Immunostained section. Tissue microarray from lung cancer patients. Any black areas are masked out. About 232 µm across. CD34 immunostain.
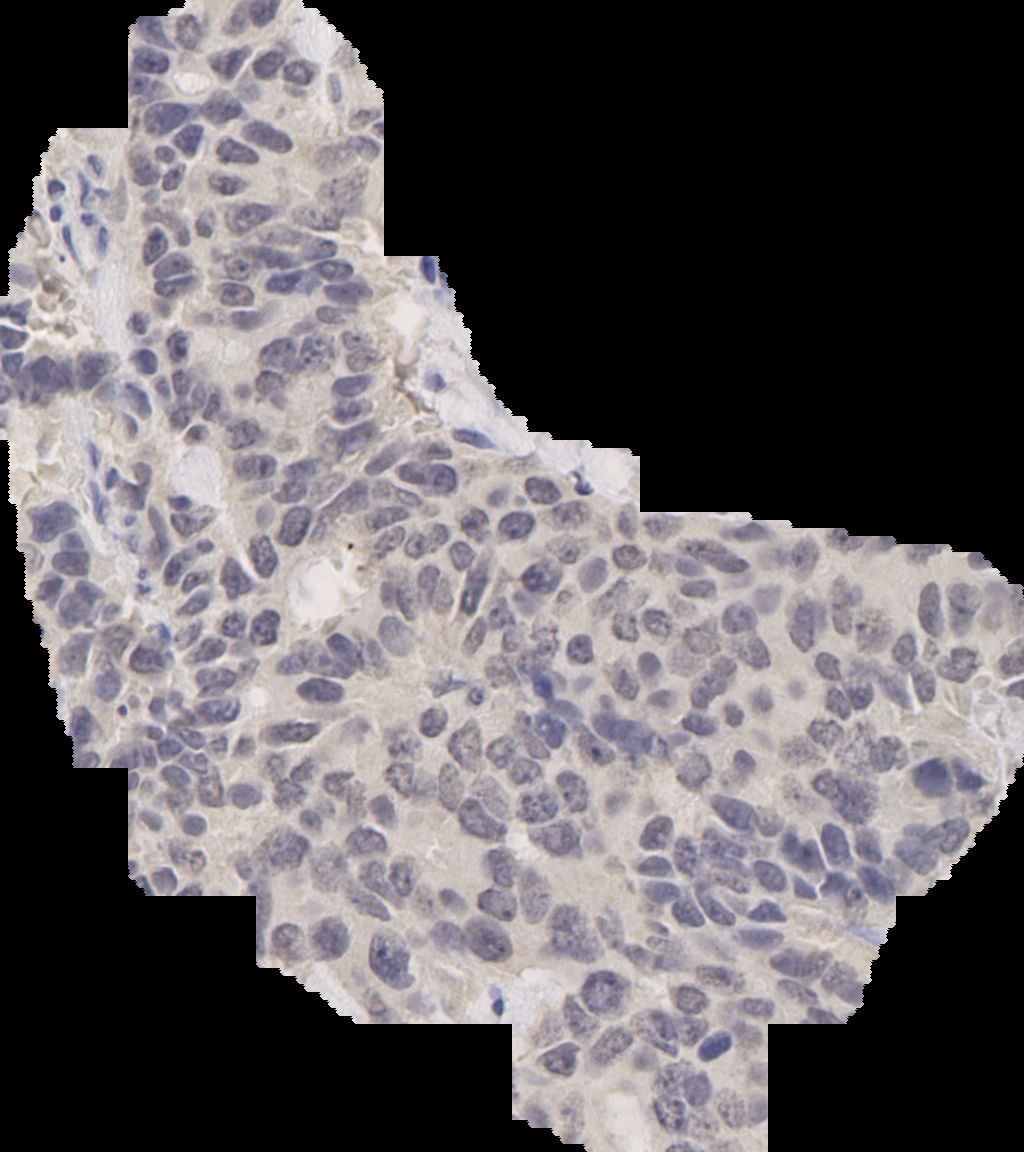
Tissue: tumor